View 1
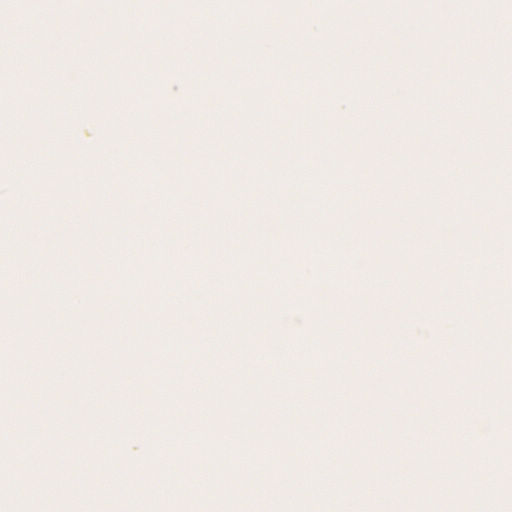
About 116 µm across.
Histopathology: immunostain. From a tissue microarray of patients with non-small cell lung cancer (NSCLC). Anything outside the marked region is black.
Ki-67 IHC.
{"tissue": "background"}
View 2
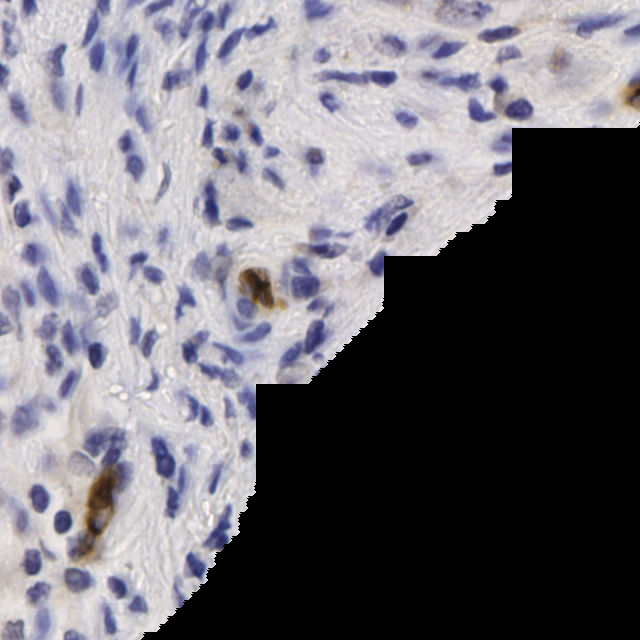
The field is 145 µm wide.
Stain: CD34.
{"tissue": "stroma"}
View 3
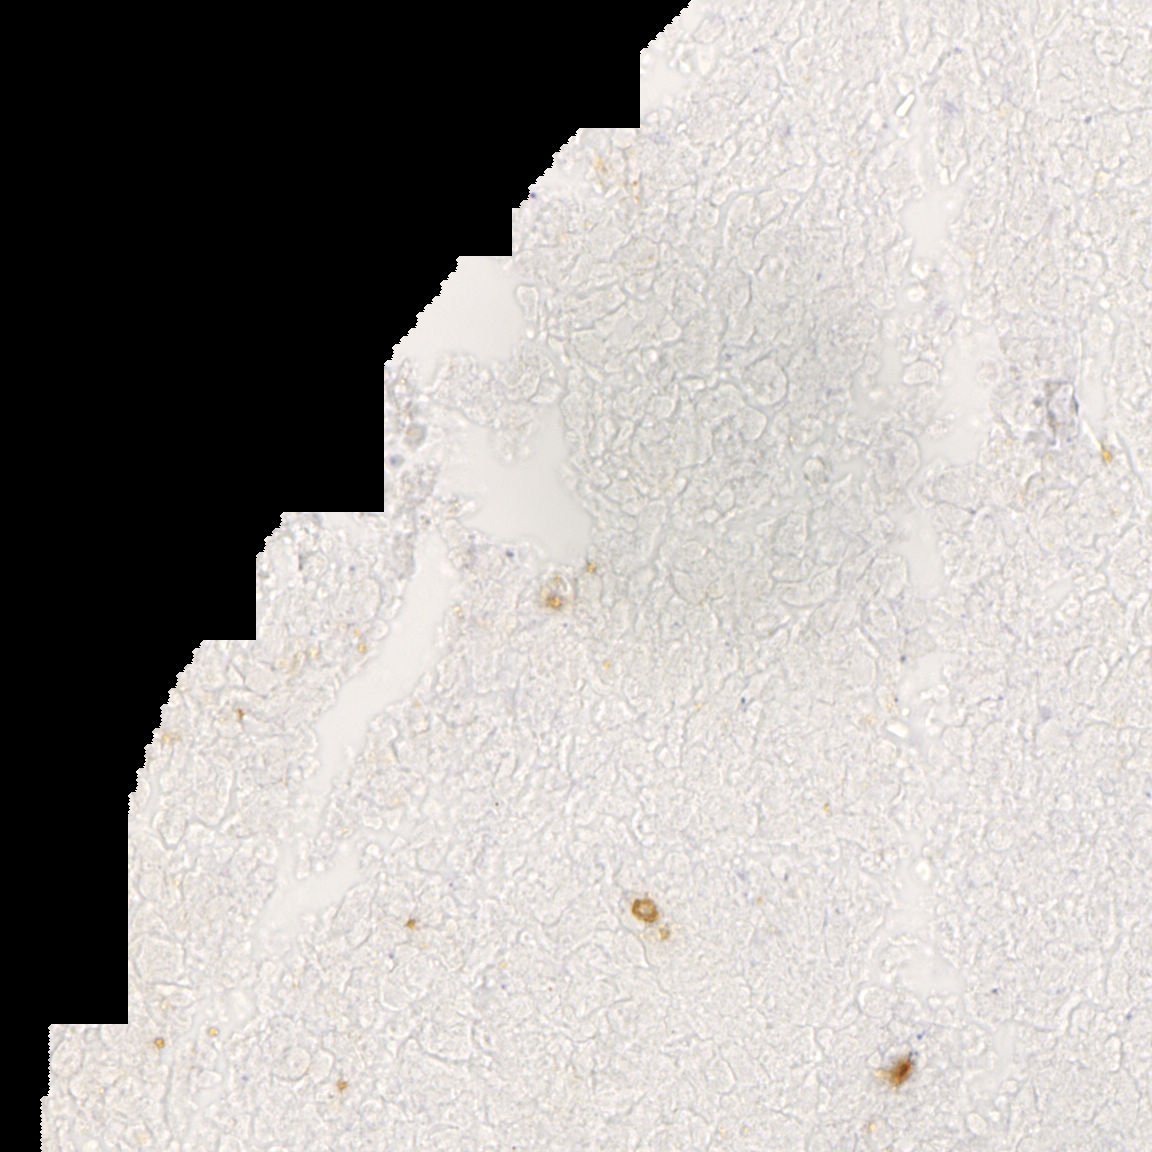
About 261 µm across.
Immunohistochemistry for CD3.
{"tissue": "necrosis"}